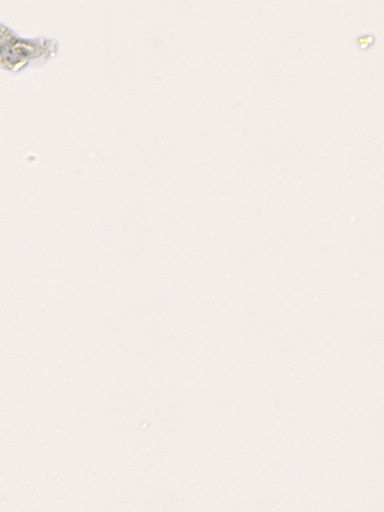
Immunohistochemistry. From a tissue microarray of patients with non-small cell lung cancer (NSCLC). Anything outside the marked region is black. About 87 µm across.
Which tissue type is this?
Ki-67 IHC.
Background.